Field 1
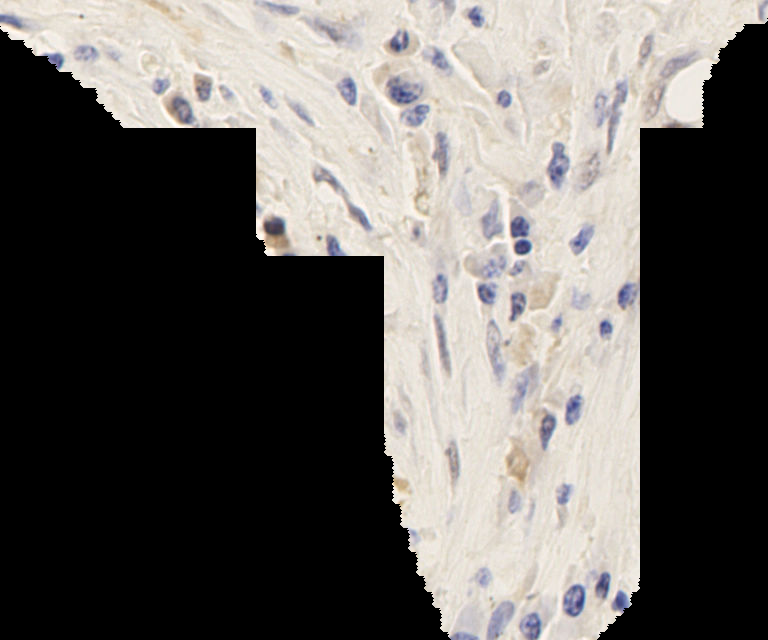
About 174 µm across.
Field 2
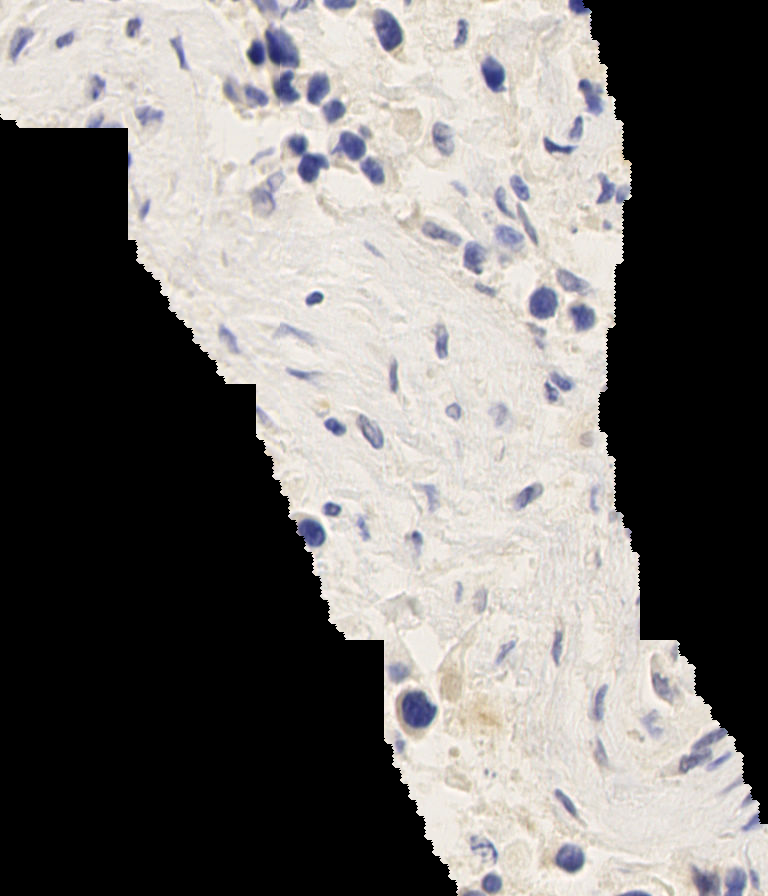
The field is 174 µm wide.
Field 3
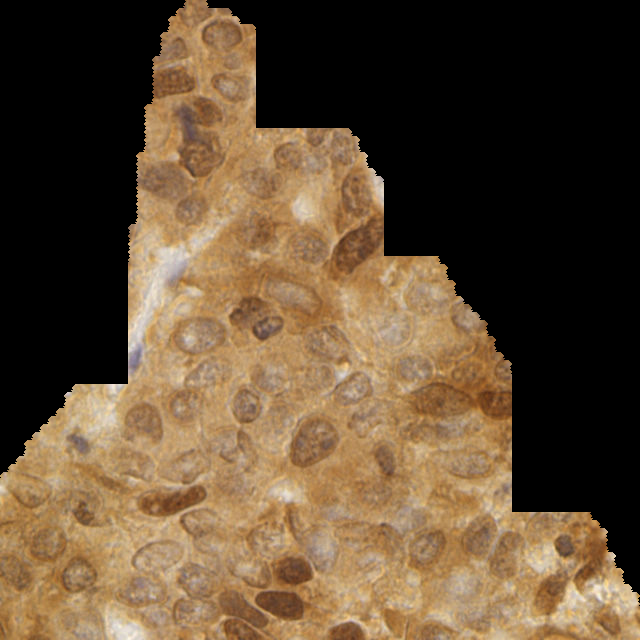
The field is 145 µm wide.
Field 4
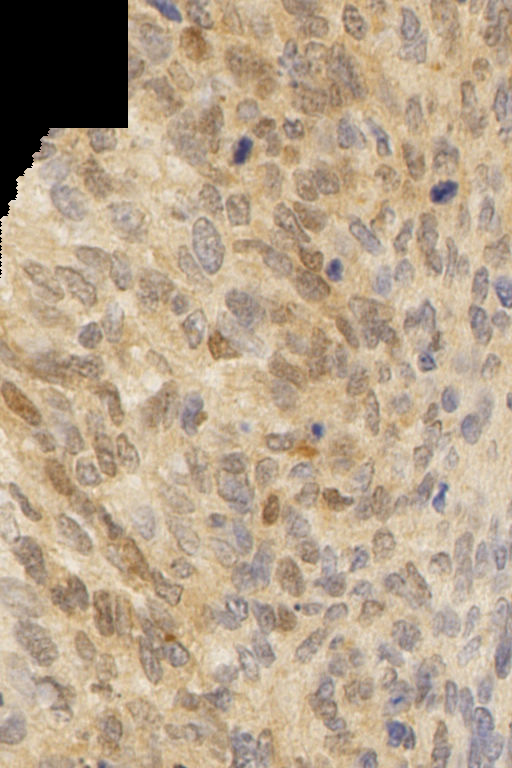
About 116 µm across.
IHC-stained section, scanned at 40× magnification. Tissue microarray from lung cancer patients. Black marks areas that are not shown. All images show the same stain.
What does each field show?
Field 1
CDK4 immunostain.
Stromal tissue.
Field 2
Stromal tissue.
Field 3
Tumor.
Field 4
Tumor.